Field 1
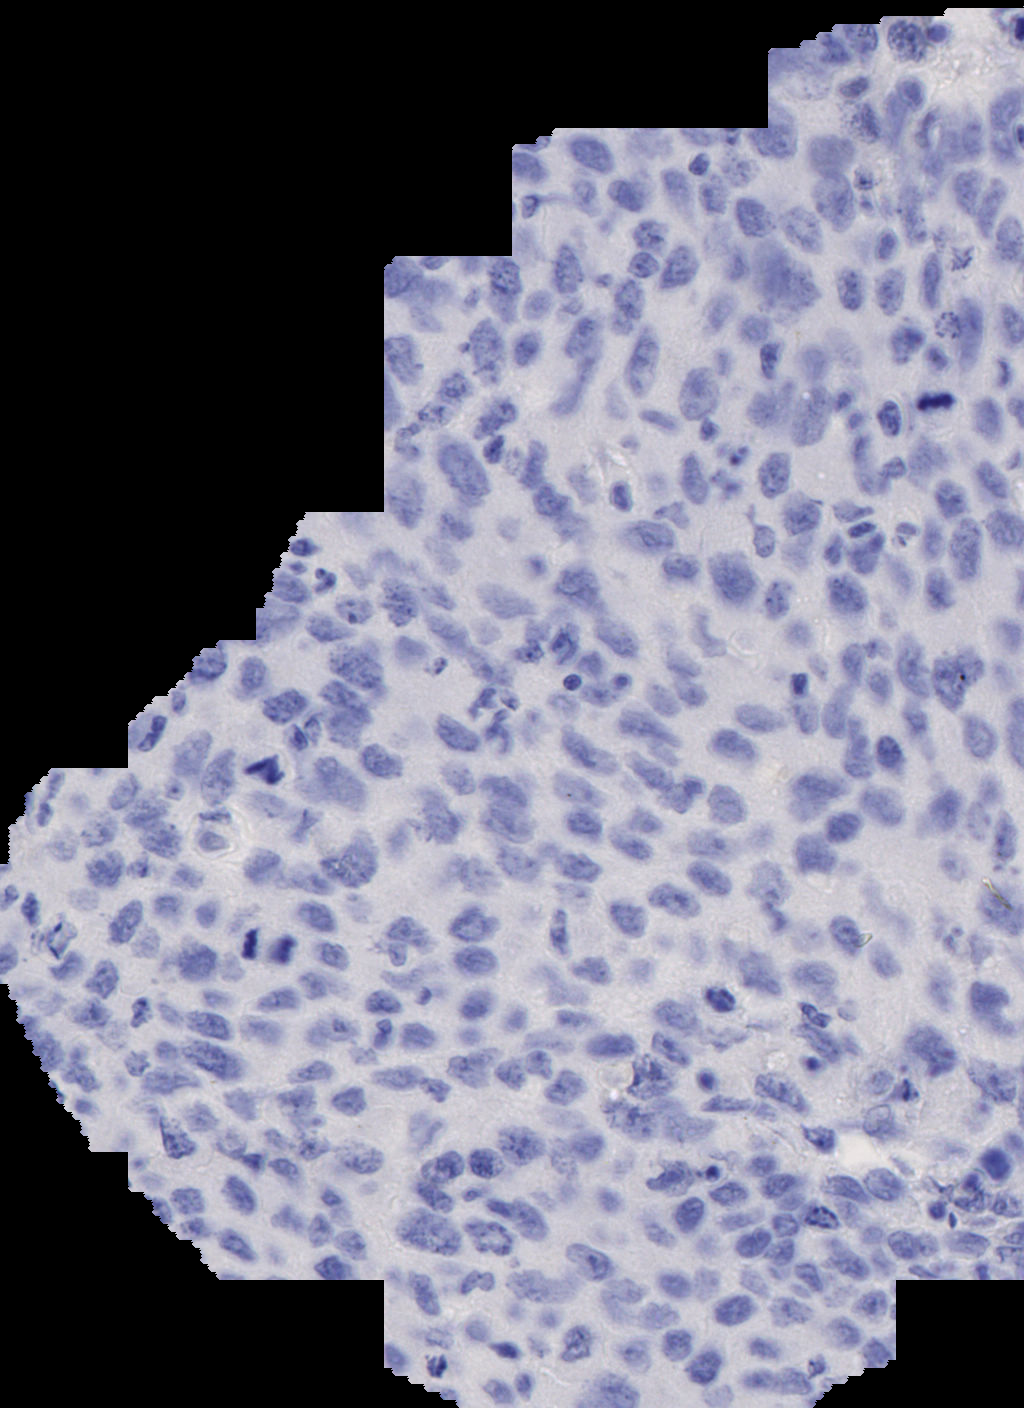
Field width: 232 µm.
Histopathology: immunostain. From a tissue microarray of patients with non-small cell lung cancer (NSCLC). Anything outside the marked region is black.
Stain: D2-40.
This field shows tumor.
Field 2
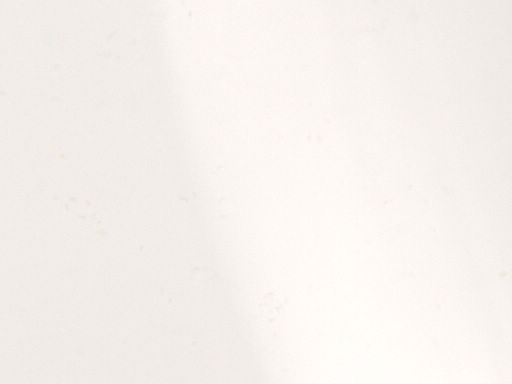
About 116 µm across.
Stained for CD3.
Tissue type: background.
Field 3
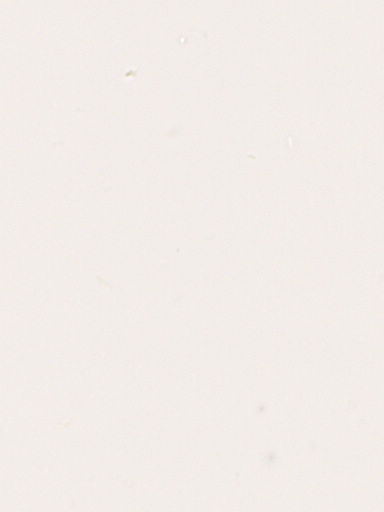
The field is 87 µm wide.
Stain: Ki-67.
Tissue type: background.
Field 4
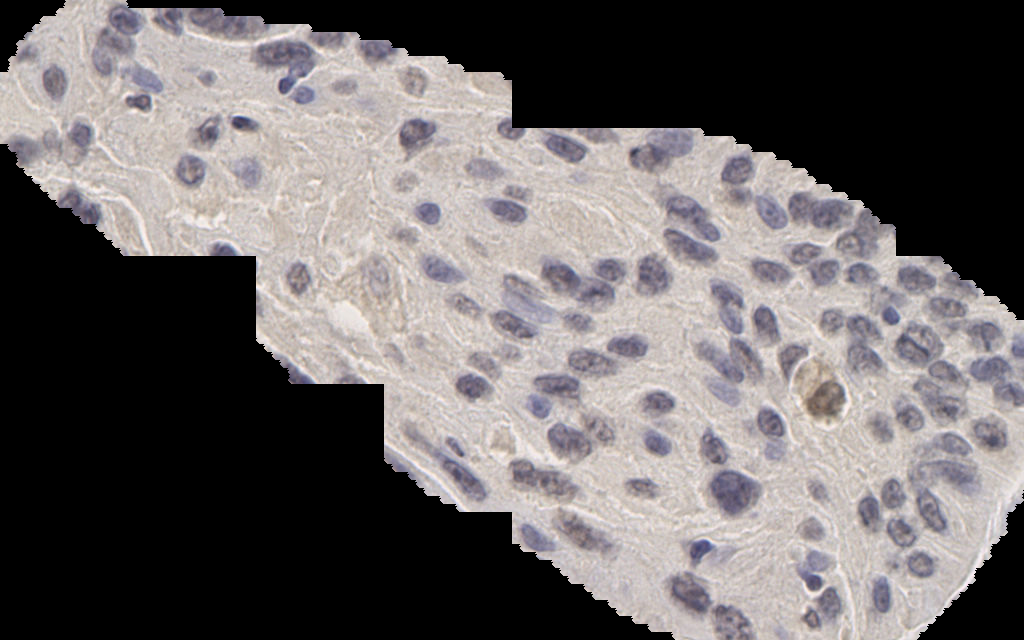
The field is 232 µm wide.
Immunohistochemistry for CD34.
Tumor.